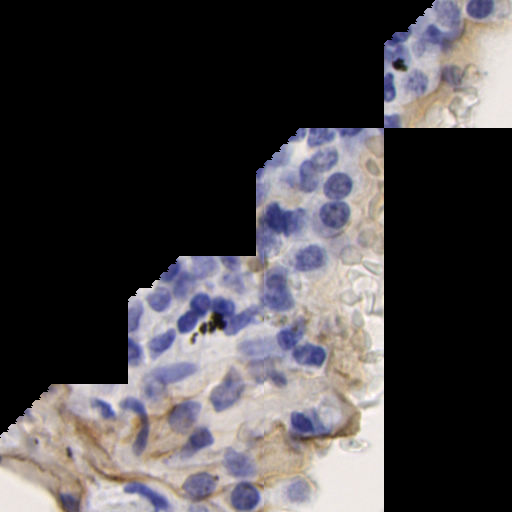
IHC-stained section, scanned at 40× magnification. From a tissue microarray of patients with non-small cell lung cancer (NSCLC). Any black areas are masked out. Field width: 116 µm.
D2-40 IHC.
The region was marked as alveolar tissue.